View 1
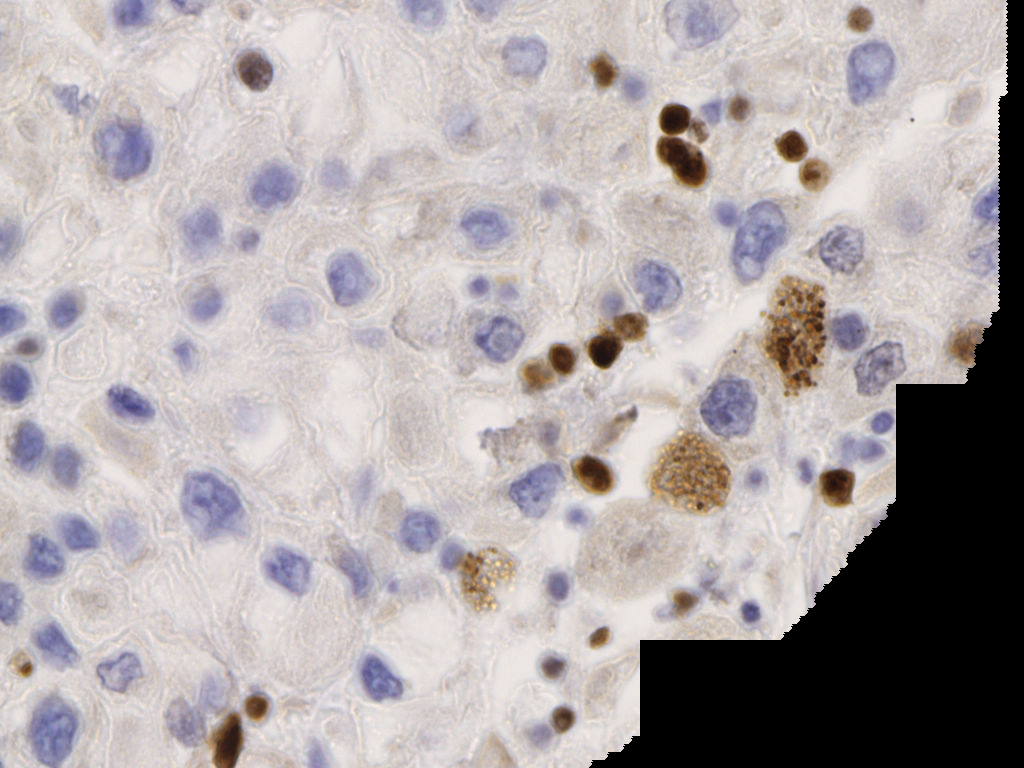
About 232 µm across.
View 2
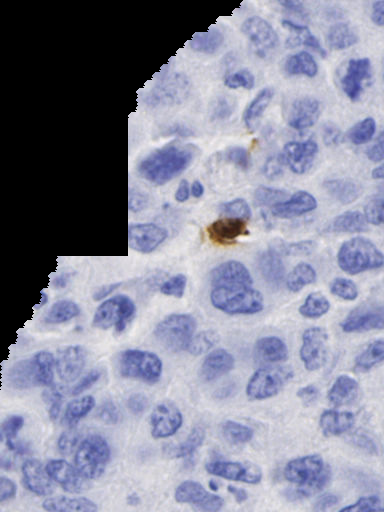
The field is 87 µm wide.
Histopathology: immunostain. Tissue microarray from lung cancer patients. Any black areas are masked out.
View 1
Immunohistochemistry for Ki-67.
Tumor.
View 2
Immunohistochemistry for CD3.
The region was marked as tumor.